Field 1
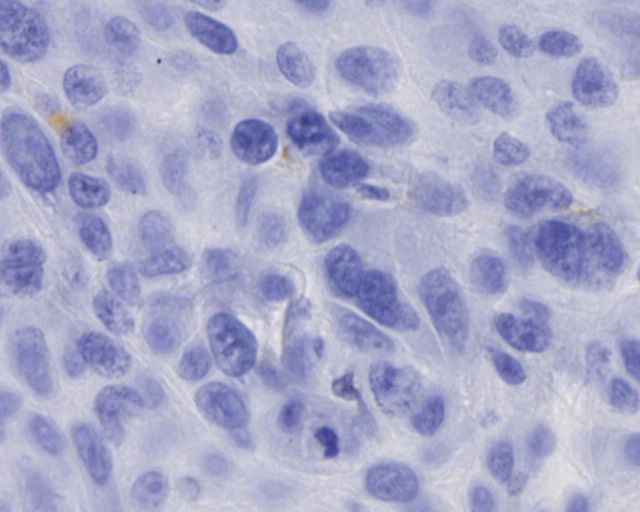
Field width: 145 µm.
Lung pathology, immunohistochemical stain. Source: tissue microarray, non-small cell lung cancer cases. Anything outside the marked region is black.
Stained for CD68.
Tissue type: tumor cells.
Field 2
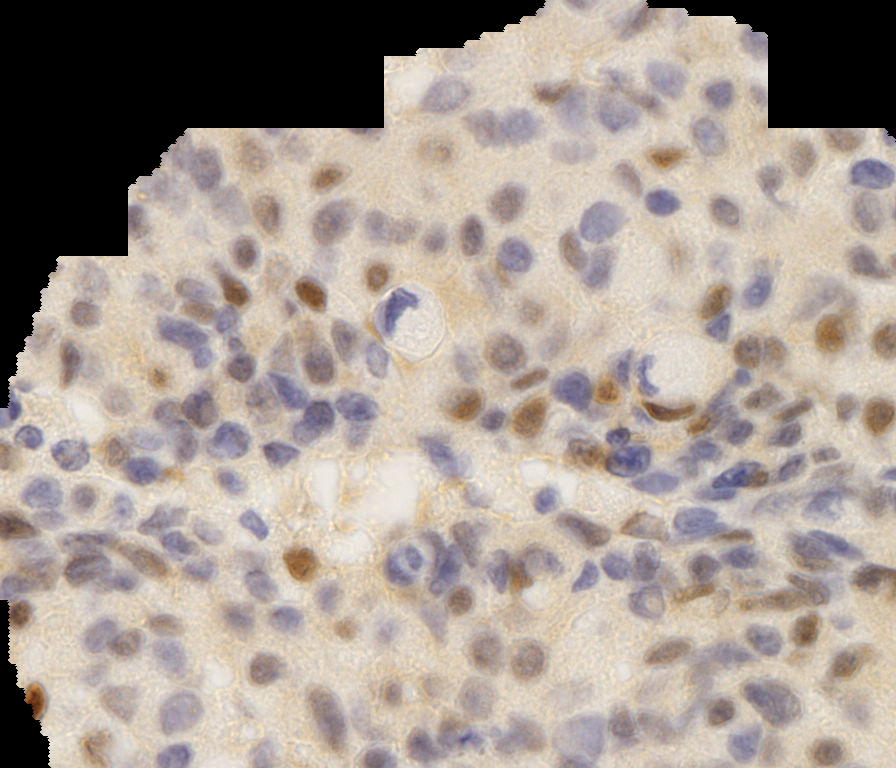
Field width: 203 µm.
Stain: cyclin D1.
The region was marked as tumor cells.
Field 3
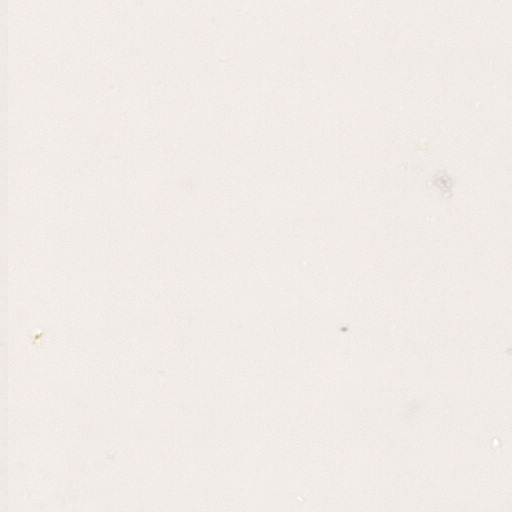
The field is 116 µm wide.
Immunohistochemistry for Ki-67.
Labeled "background".